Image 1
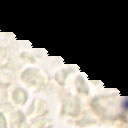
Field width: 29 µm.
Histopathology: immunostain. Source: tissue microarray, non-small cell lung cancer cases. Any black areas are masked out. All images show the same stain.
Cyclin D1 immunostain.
Predominantly alveoli.
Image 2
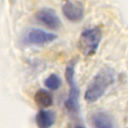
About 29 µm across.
Alveoli.
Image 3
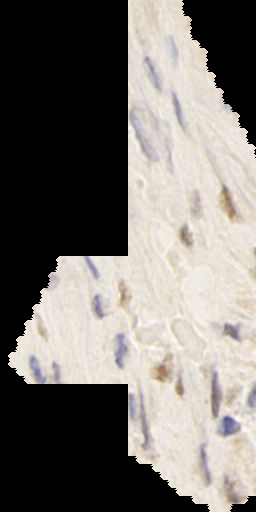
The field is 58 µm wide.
The field consists mainly of stromal tissue.
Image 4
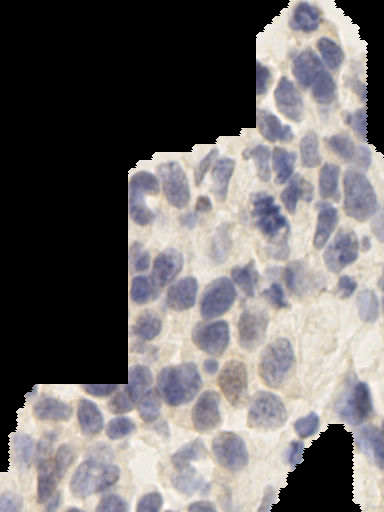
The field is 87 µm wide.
The field consists mainly of tumor cells.